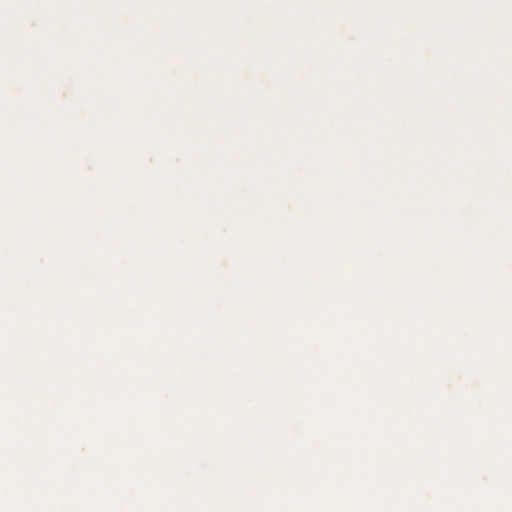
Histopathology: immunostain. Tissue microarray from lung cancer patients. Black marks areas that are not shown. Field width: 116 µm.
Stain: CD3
Tissue: background